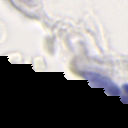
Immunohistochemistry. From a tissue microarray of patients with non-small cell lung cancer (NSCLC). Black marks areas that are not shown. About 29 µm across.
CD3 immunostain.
The field consists mainly of alveolar tissue.